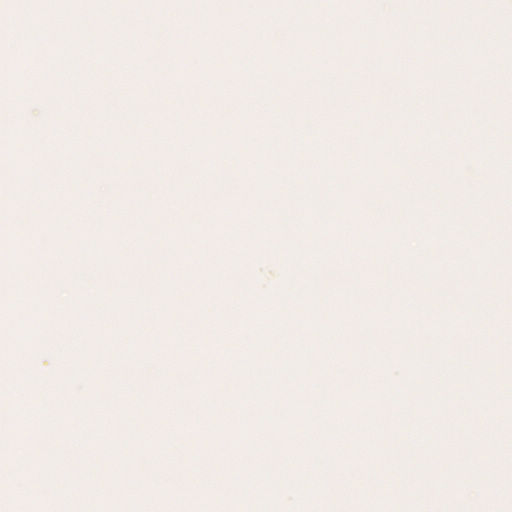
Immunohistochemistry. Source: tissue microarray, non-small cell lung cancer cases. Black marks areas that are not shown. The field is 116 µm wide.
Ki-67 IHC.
Tissue type: background.